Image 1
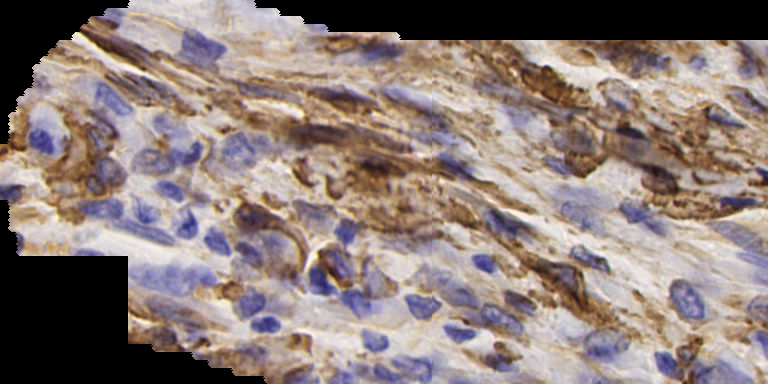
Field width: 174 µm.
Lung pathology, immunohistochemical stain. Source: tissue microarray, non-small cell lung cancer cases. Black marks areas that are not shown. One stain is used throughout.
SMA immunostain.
Stromal tissue.
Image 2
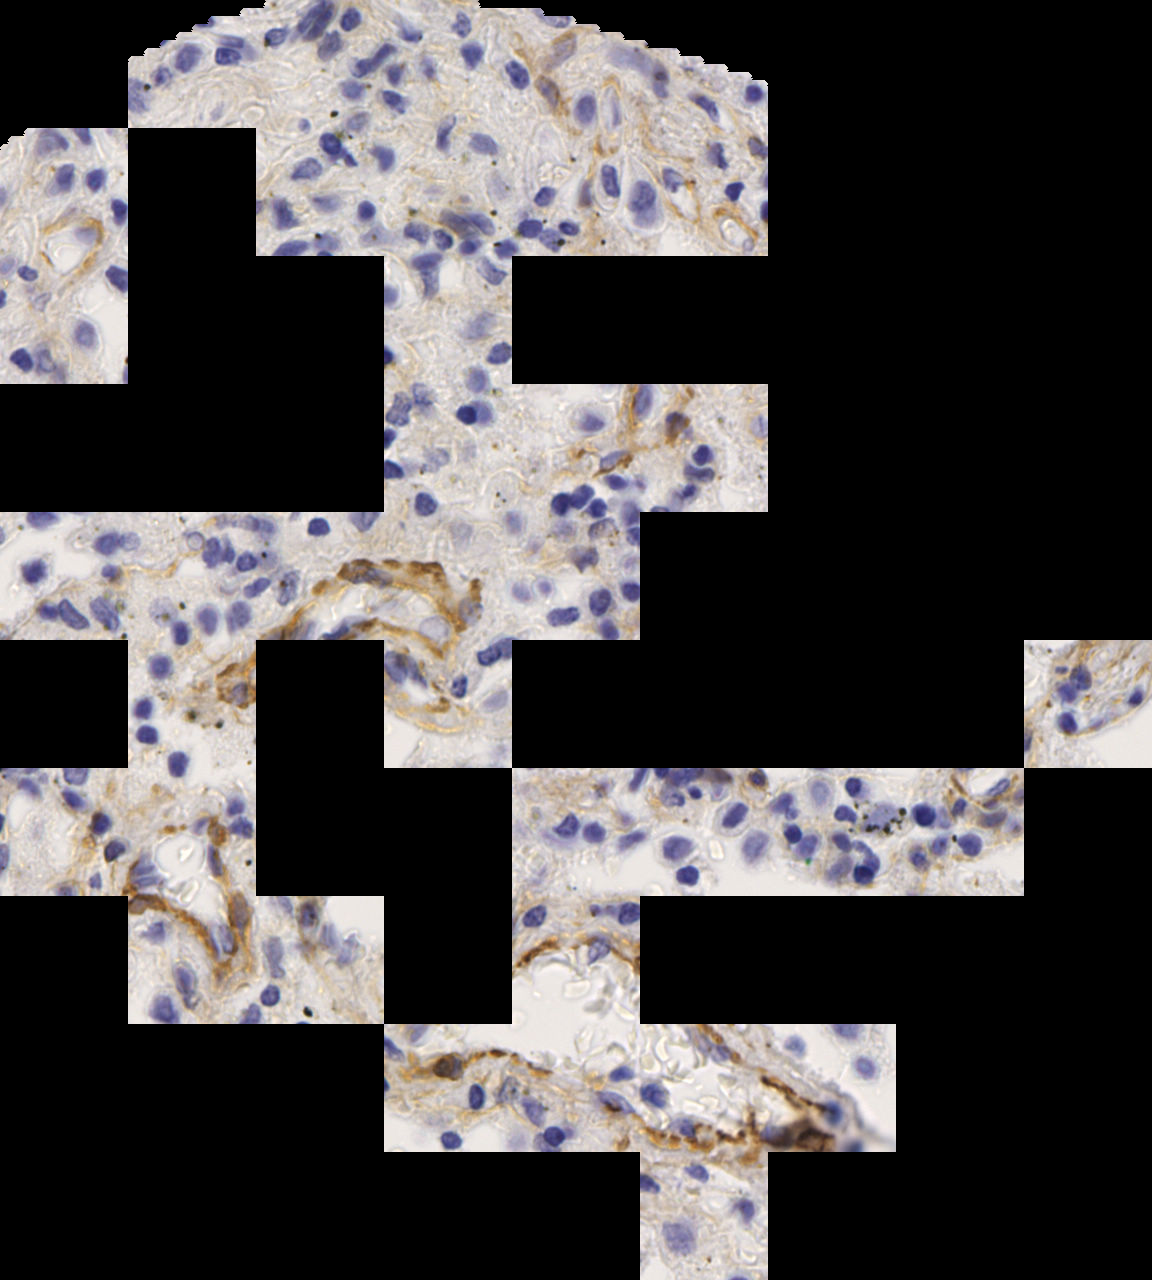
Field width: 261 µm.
Tissue type: alveoli.
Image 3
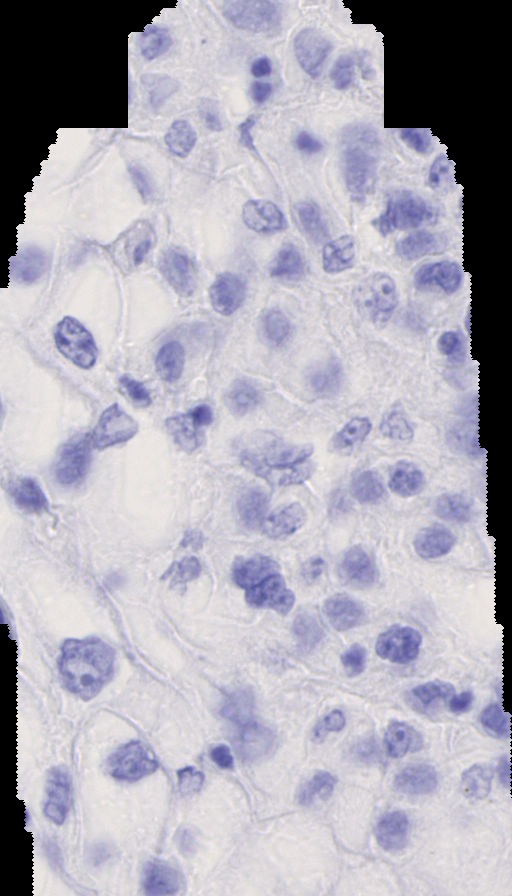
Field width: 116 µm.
Tumor cells.
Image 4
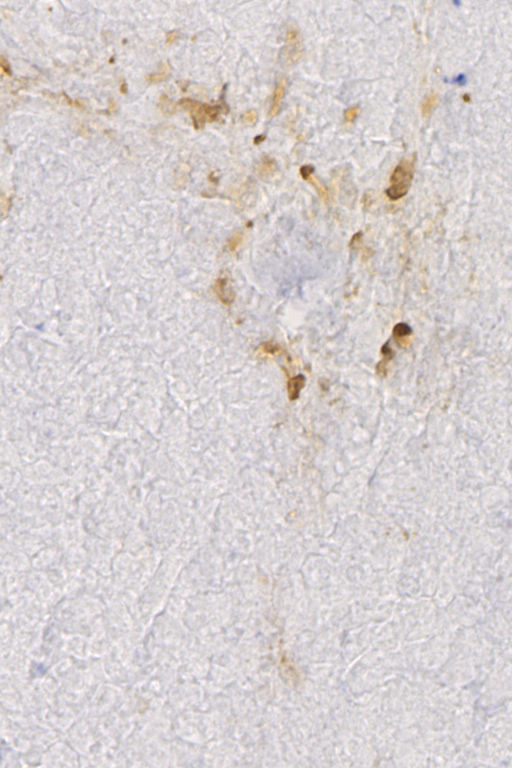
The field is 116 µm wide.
Tissue type: necrosis.